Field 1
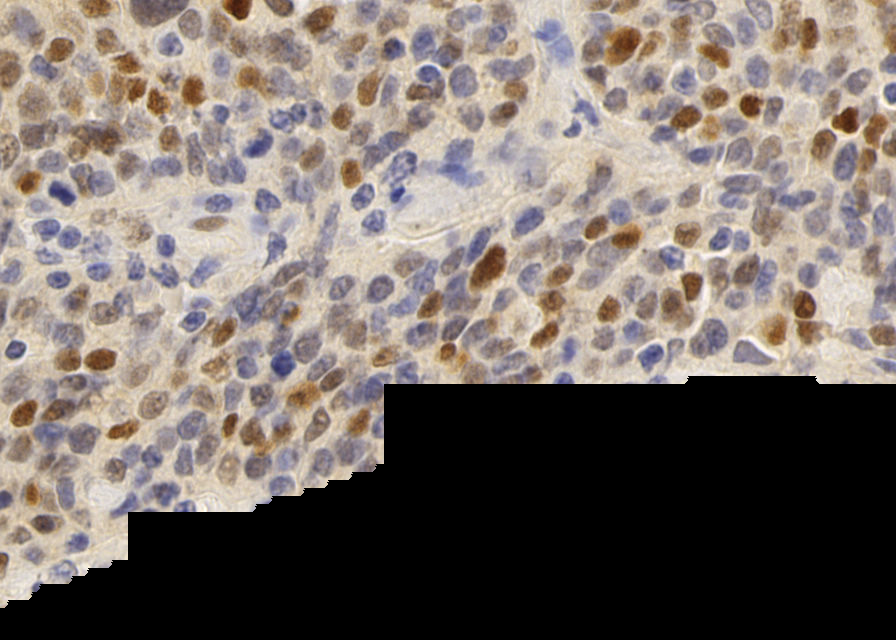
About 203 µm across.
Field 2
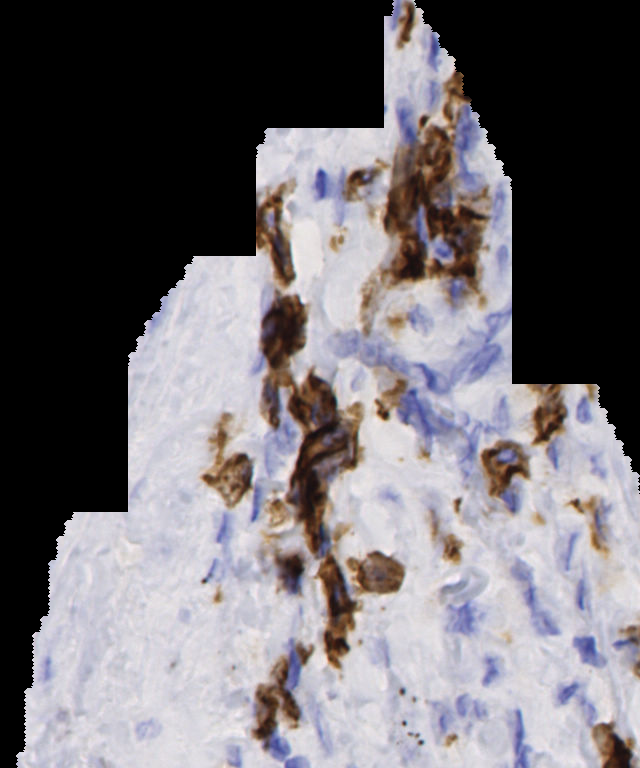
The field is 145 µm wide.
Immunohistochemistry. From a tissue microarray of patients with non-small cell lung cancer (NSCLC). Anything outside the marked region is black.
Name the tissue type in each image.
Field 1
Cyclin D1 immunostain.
Tumor cells.
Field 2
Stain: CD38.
Stromal tissue.